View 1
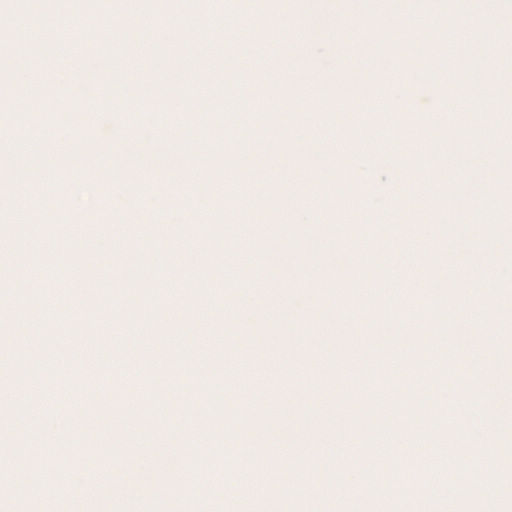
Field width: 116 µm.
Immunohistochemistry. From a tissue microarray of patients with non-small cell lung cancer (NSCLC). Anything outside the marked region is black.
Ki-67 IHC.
Background.
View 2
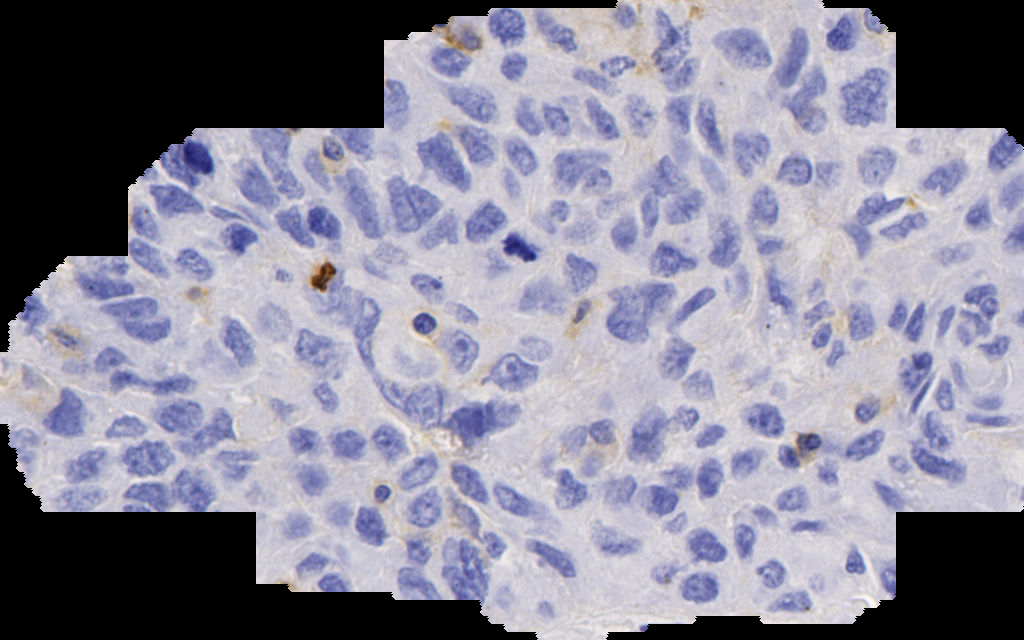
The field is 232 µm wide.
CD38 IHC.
The region was marked as tumor tissue.
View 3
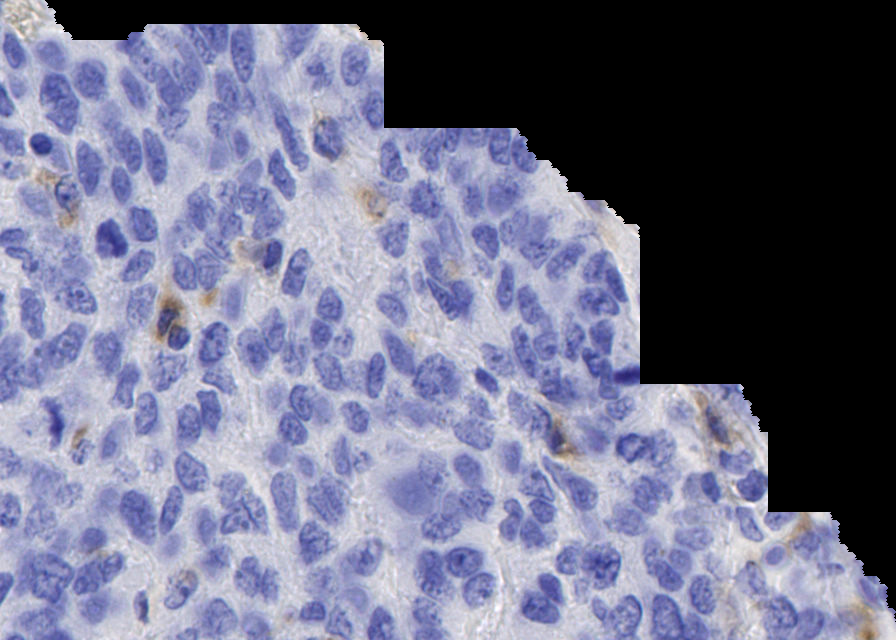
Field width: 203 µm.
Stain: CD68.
Tissue type: tumor tissue.